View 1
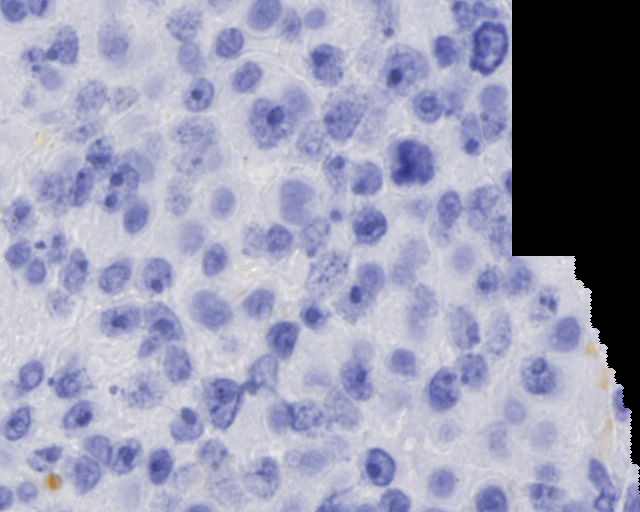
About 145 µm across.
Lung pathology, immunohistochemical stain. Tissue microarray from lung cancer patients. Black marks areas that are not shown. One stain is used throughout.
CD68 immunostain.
{"tissue": "tumor"}
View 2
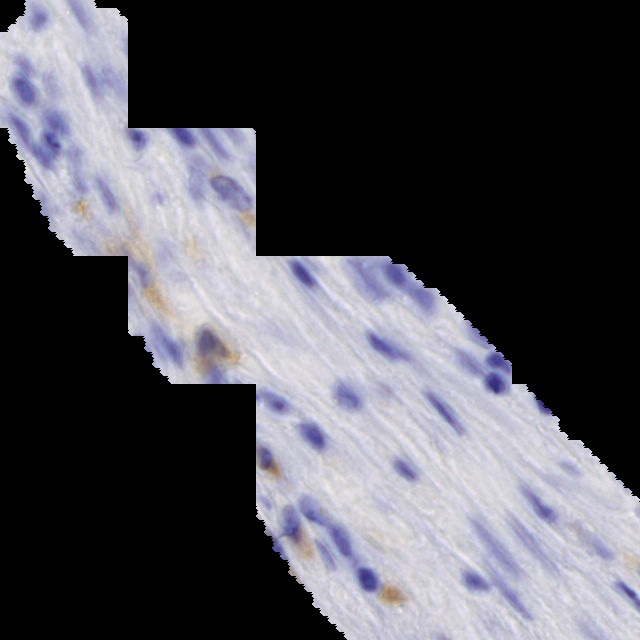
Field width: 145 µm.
{"tissue": "stroma"}